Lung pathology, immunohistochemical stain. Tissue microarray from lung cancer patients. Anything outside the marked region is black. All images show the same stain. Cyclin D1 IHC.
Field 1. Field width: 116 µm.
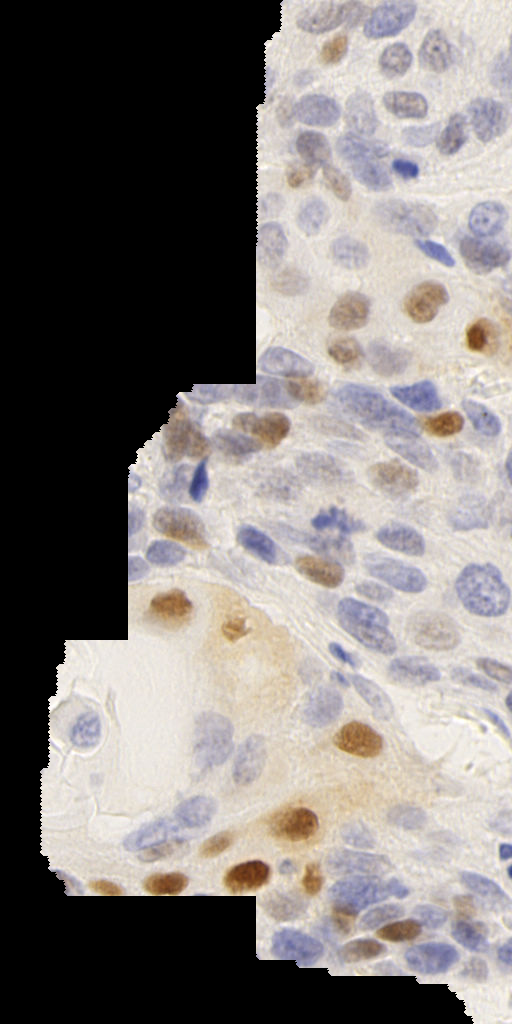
Tumor cells.
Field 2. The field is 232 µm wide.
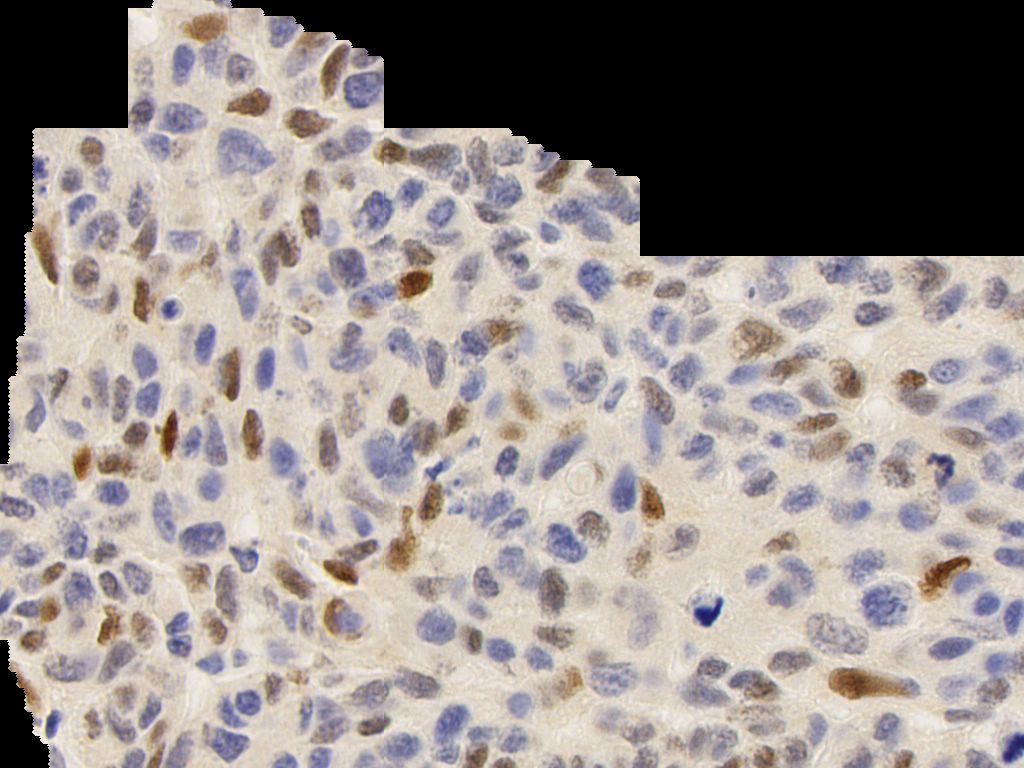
Tumor cells.
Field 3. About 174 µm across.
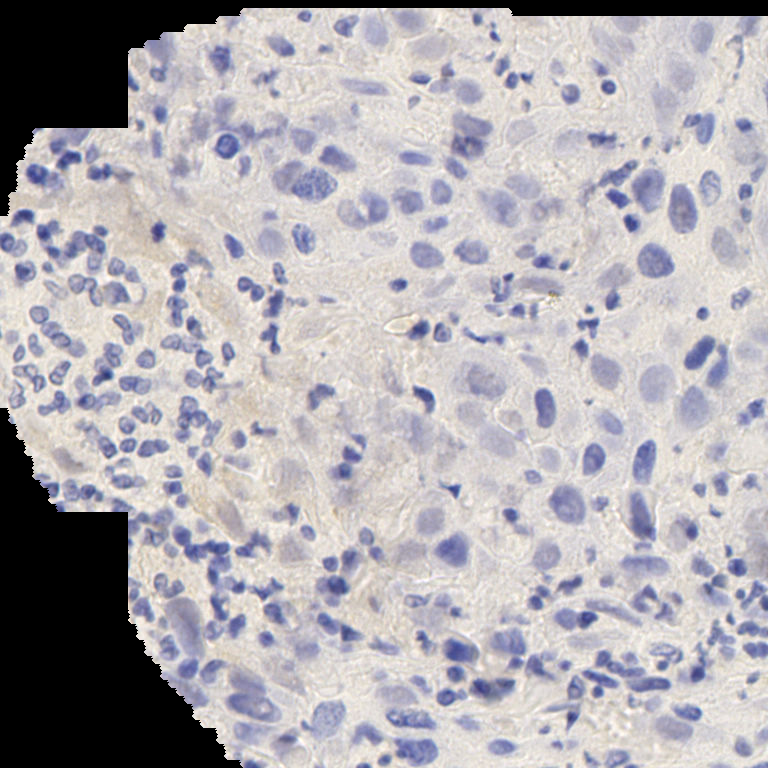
Tissue type: stroma.